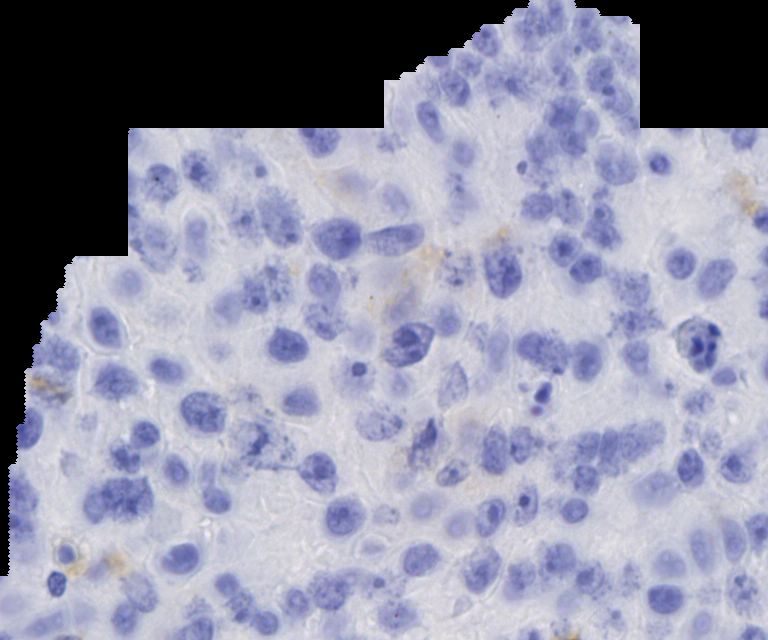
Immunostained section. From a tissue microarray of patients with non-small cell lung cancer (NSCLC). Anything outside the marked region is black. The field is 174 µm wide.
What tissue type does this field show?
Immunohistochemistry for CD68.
Tumor tissue.